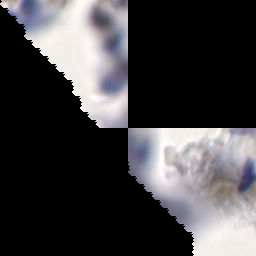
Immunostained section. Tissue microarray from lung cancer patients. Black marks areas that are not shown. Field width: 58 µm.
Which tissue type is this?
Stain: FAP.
Alveoli.